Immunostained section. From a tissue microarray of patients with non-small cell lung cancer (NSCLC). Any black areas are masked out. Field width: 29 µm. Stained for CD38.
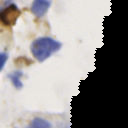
Alveoli.